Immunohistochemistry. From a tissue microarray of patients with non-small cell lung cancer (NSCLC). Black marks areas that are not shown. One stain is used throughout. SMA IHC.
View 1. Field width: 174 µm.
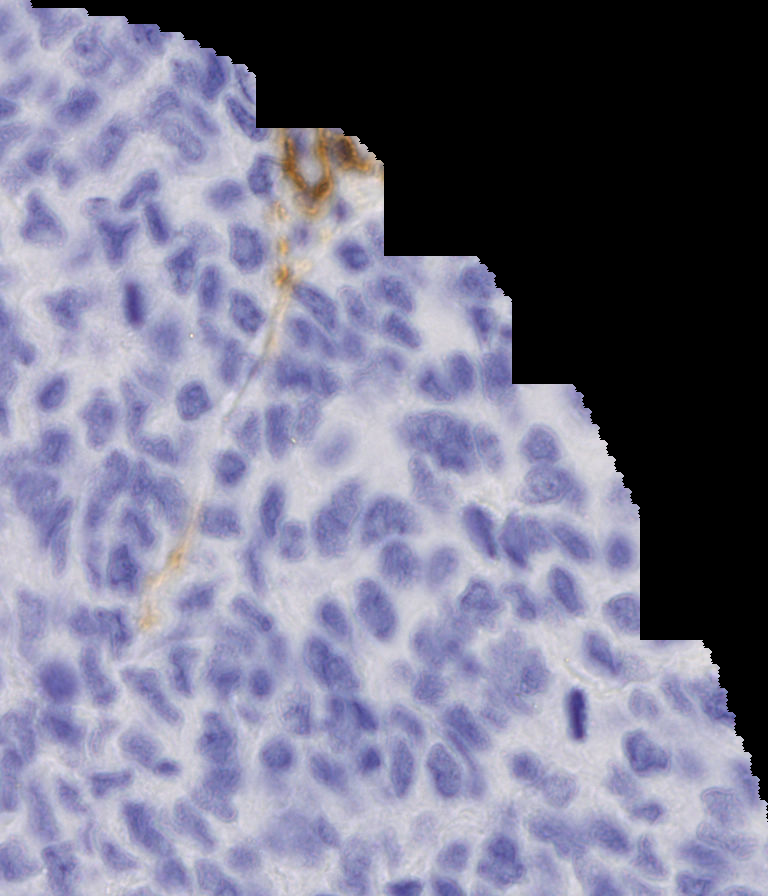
The field consists mainly of tumor cells.
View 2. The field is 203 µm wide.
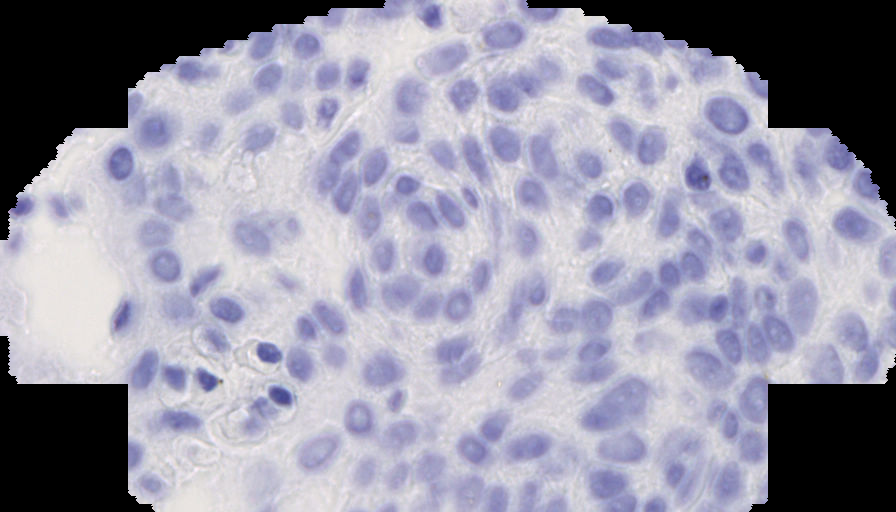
This field shows tumor cells.